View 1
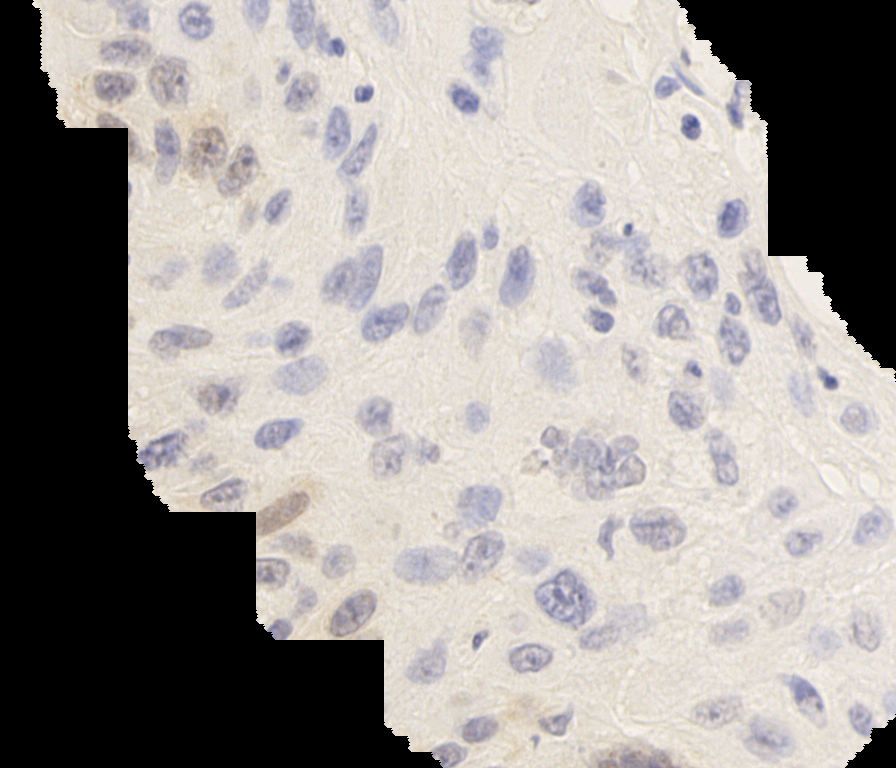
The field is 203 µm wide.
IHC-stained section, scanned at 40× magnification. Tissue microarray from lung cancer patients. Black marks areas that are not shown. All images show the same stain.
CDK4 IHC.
The field consists mainly of tumor tissue.
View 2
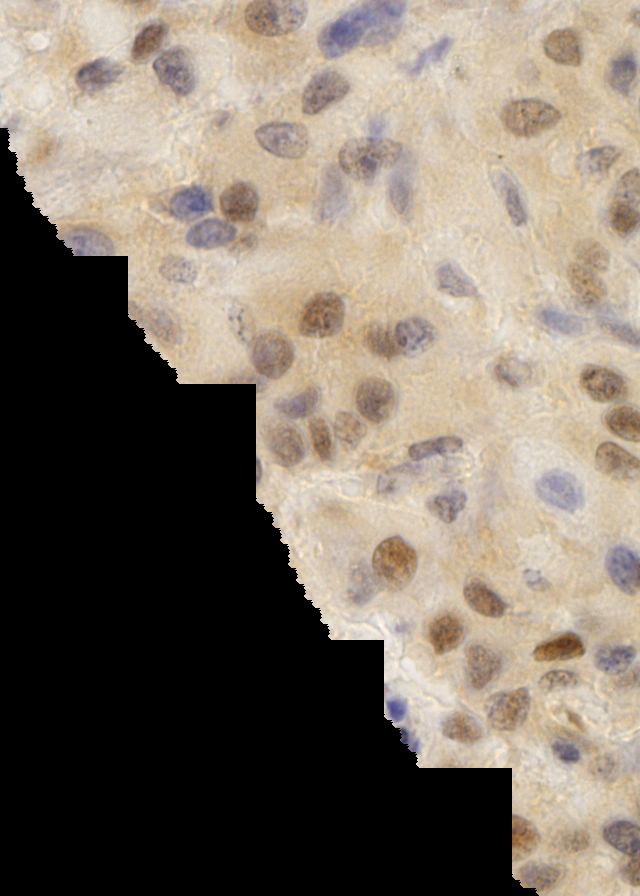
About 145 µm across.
The region was marked as tumor tissue.
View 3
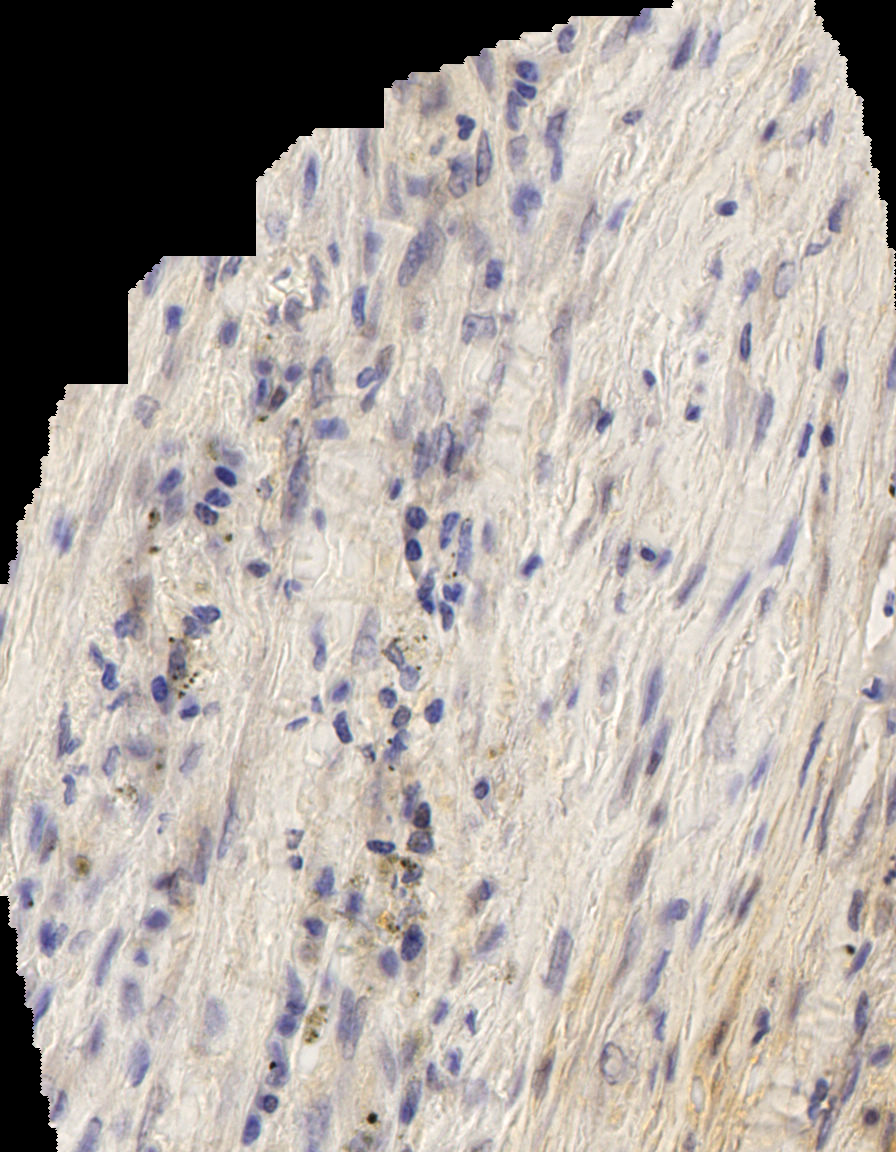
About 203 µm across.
Stroma.
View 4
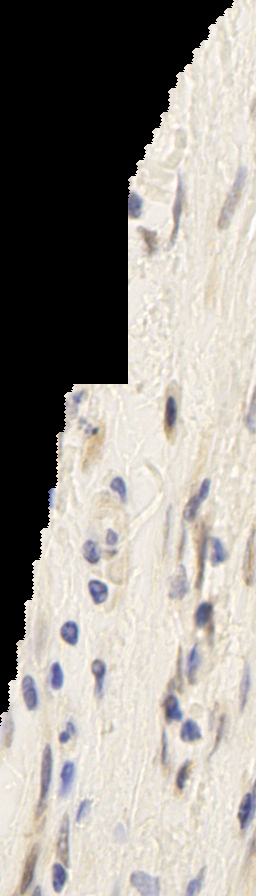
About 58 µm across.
Stroma.